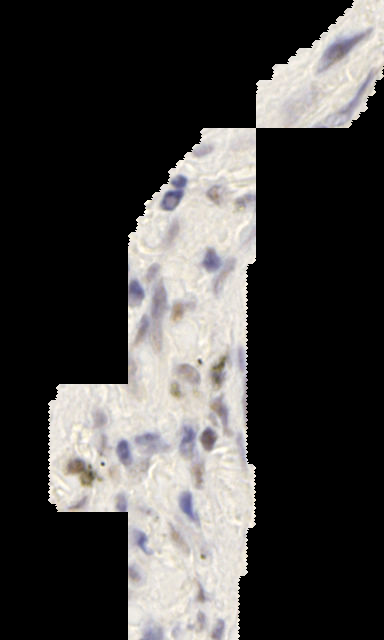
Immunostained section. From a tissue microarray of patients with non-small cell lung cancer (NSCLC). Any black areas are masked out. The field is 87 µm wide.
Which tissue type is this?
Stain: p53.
Stroma.